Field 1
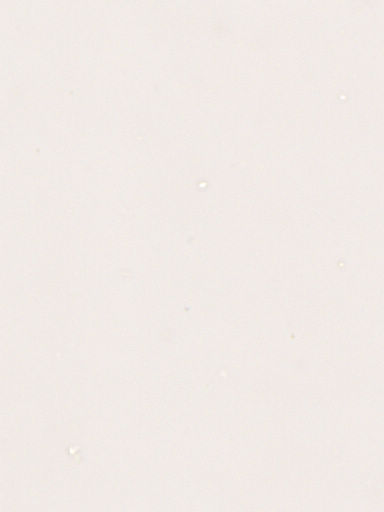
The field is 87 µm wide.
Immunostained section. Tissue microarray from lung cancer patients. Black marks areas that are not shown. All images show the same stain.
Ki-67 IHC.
{"tissue": "background"}
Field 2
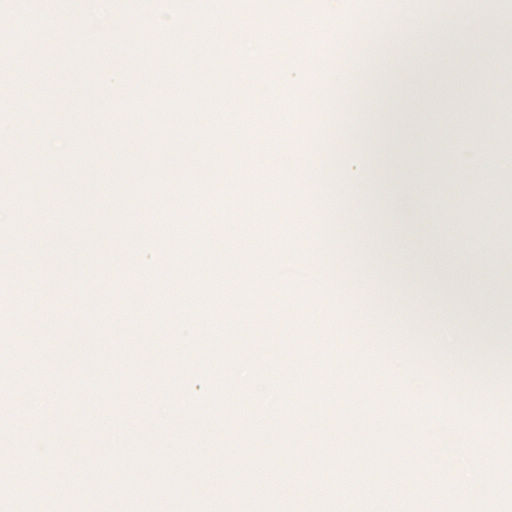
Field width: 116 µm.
{"tissue": "background"}
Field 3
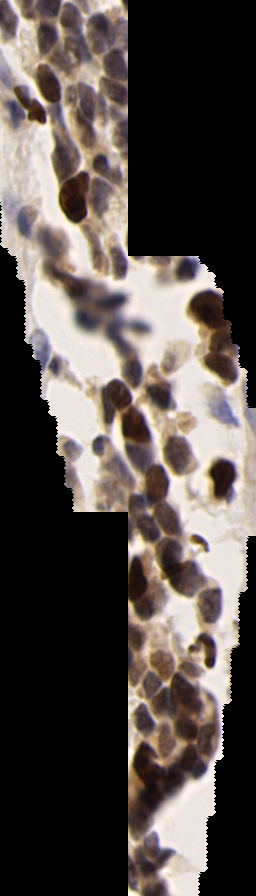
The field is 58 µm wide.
{"tissue": "tumor"}
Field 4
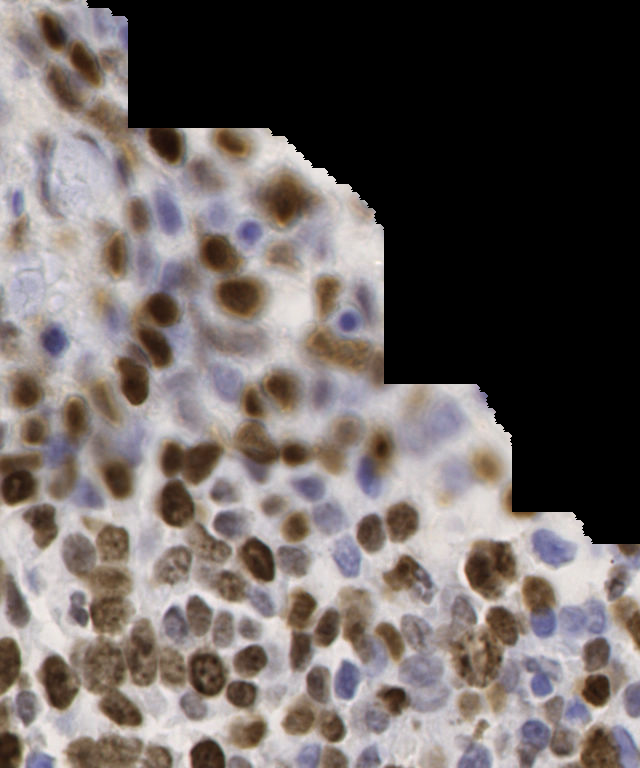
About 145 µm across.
{"tissue": "tumor"}